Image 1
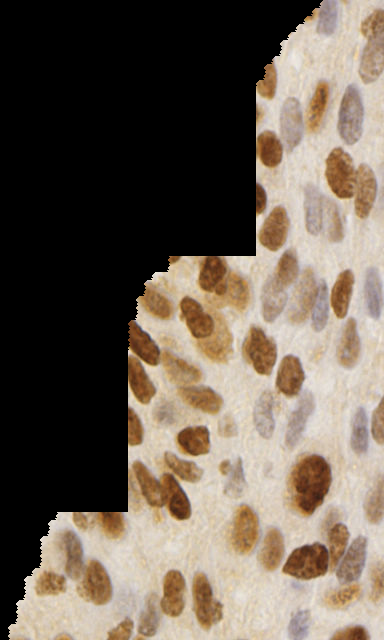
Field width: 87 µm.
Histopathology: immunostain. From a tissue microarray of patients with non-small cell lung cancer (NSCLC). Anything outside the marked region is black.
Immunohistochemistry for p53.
This field shows tumor cells.
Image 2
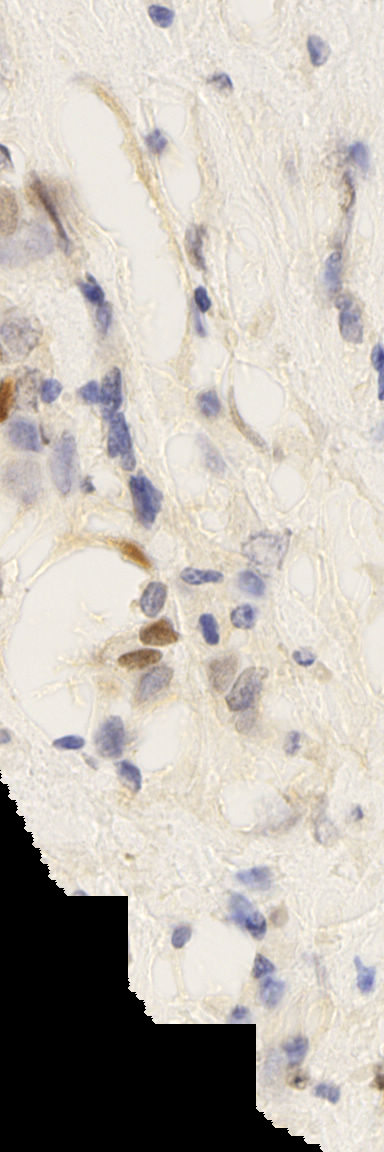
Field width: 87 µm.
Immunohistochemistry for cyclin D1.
This field shows stromal tissue.
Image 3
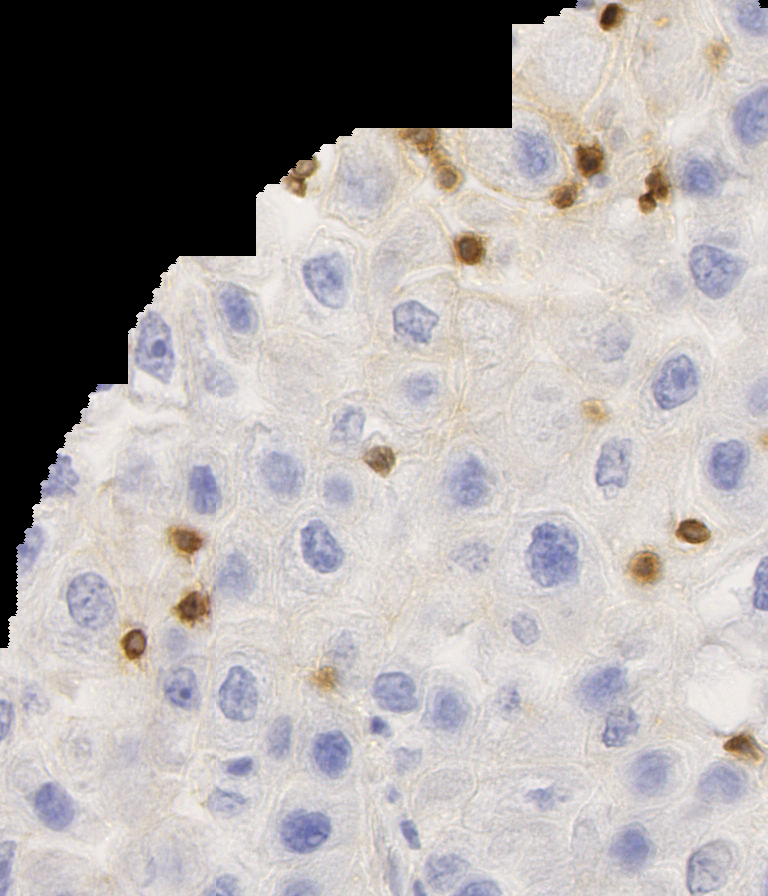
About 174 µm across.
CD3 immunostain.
Predominantly tumor cells.
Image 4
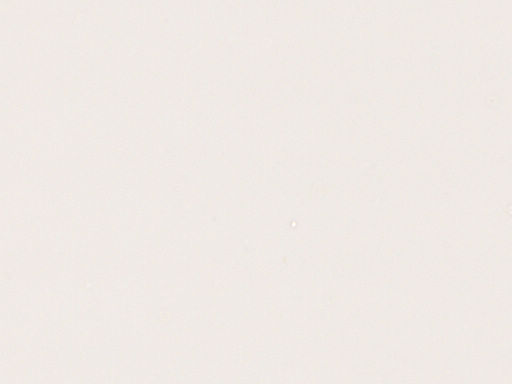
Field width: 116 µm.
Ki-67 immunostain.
Labeled "background".